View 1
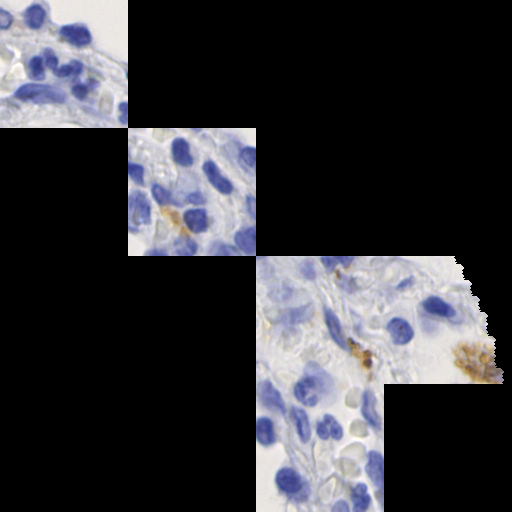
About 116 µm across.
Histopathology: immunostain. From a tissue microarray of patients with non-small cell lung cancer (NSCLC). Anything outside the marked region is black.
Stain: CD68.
This field shows alveolar tissue.
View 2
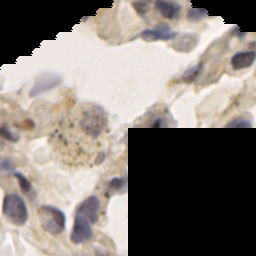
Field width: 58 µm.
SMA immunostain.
The field consists mainly of alveolar tissue.
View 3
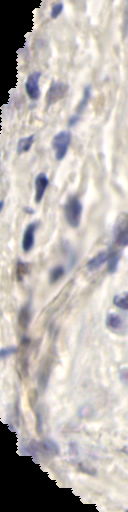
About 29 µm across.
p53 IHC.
Stroma.